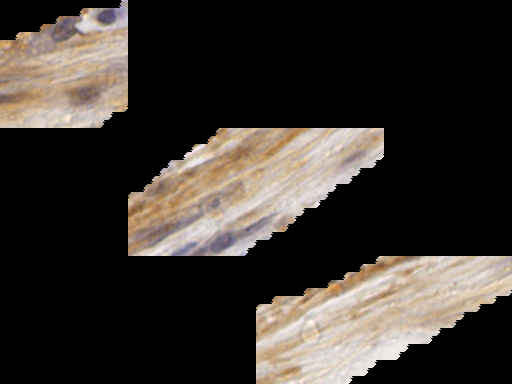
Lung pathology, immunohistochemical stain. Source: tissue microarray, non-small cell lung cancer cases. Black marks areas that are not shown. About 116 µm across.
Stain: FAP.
The region was marked as stroma.